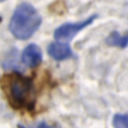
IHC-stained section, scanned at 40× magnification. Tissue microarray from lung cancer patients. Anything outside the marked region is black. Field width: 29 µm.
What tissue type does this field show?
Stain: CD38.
Alveolar tissue.